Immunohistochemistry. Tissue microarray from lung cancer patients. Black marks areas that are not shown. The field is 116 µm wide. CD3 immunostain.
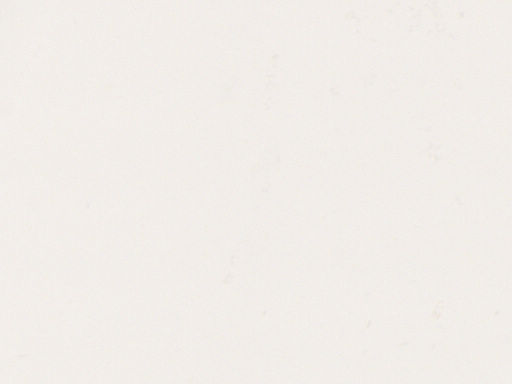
Tissue: background